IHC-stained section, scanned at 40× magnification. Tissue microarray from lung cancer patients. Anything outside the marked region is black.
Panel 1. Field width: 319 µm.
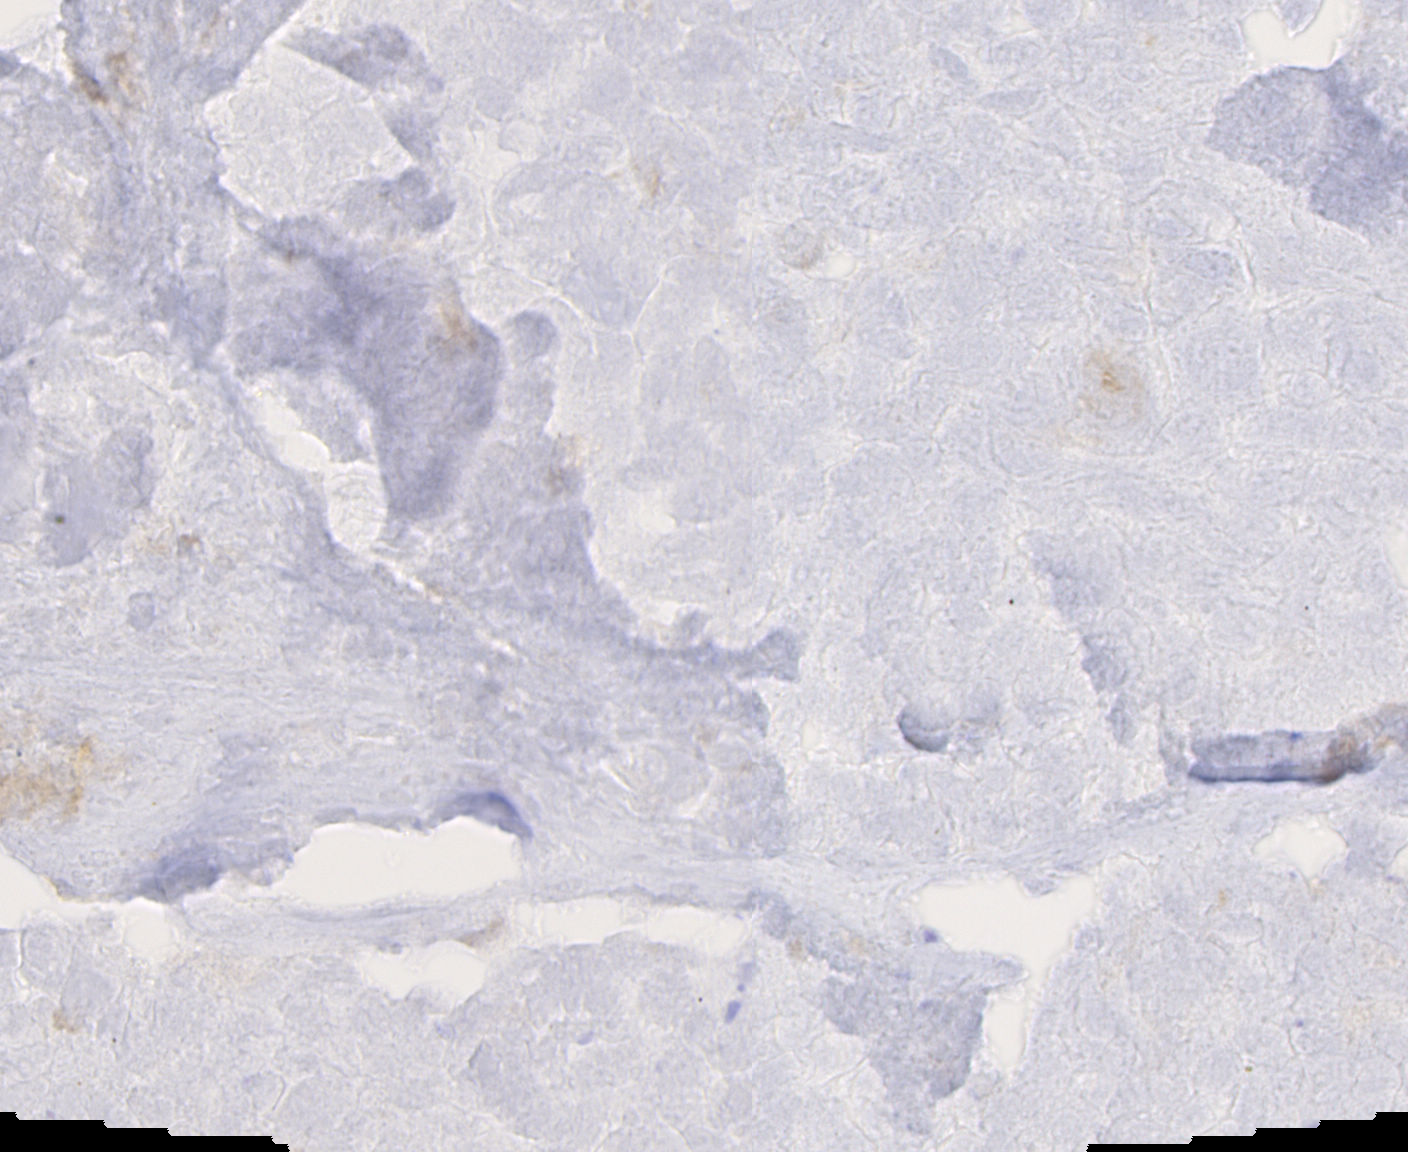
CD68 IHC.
The region was marked as necrotic tissue.
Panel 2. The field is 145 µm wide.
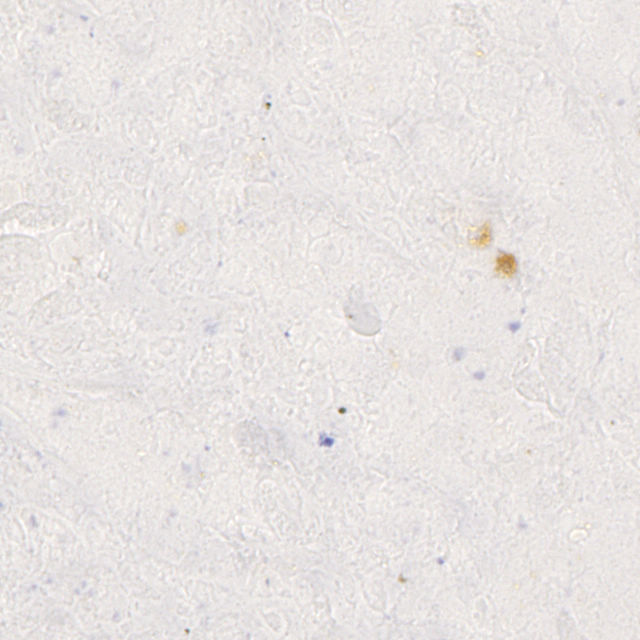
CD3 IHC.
This field shows necrotic tissue.